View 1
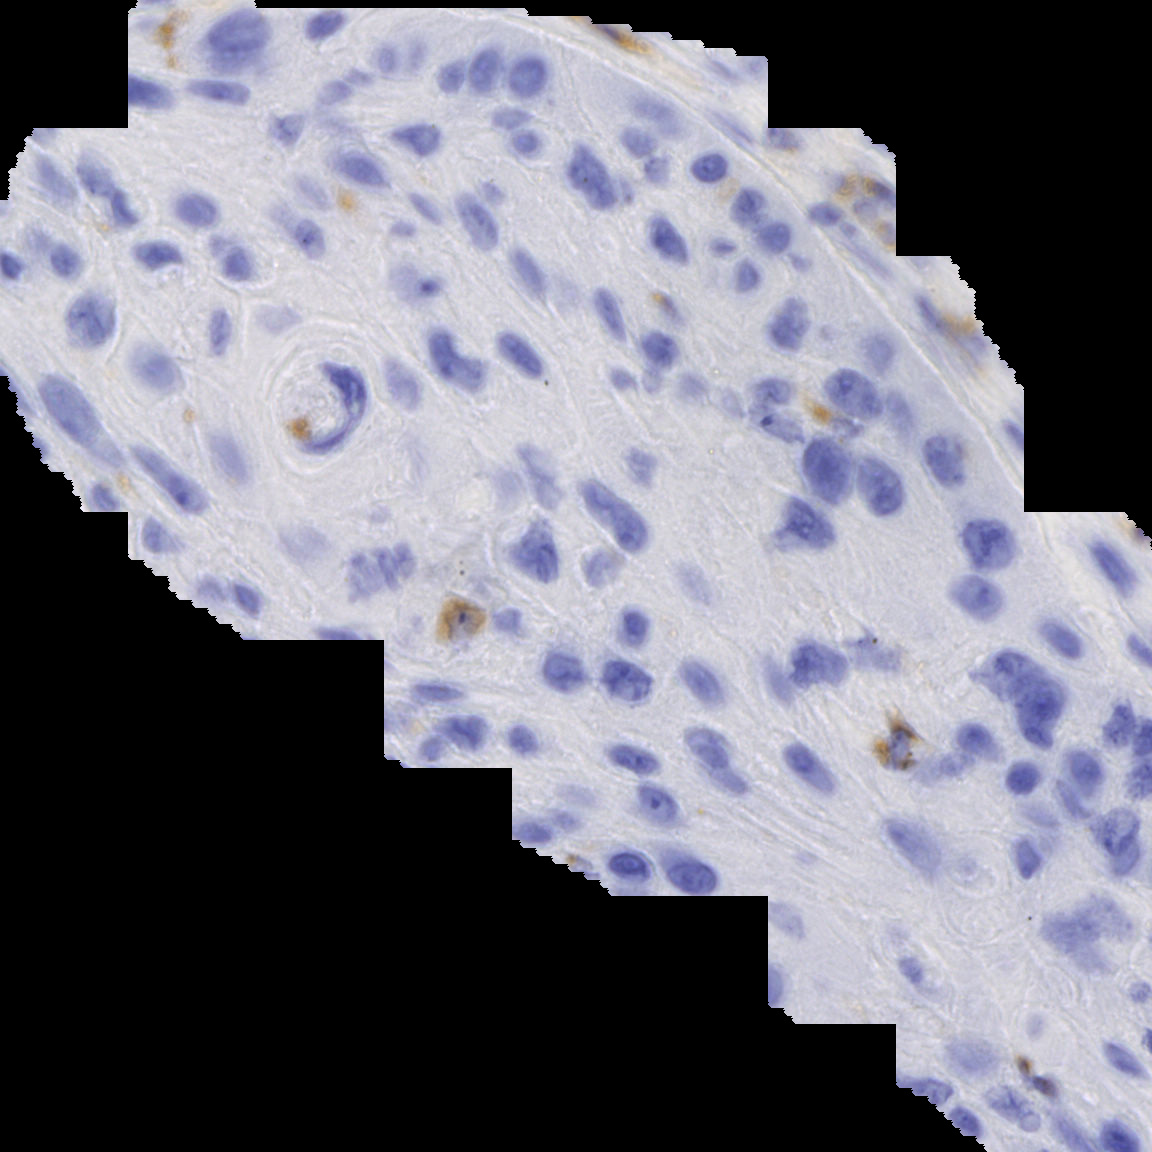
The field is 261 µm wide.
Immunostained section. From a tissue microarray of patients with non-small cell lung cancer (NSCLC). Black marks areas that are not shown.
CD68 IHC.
Tissue type: tumor tissue.
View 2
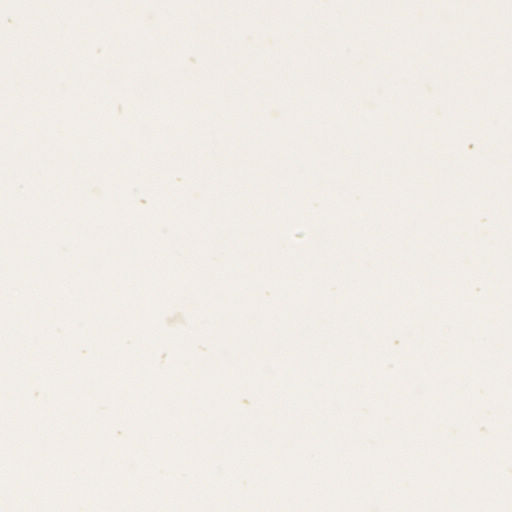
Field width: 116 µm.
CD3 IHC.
Background.
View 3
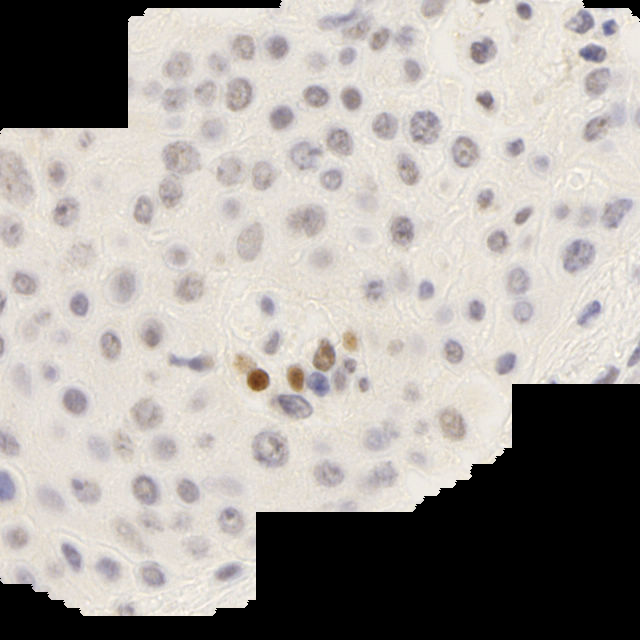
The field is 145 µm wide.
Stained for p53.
Predominantly tumor tissue.
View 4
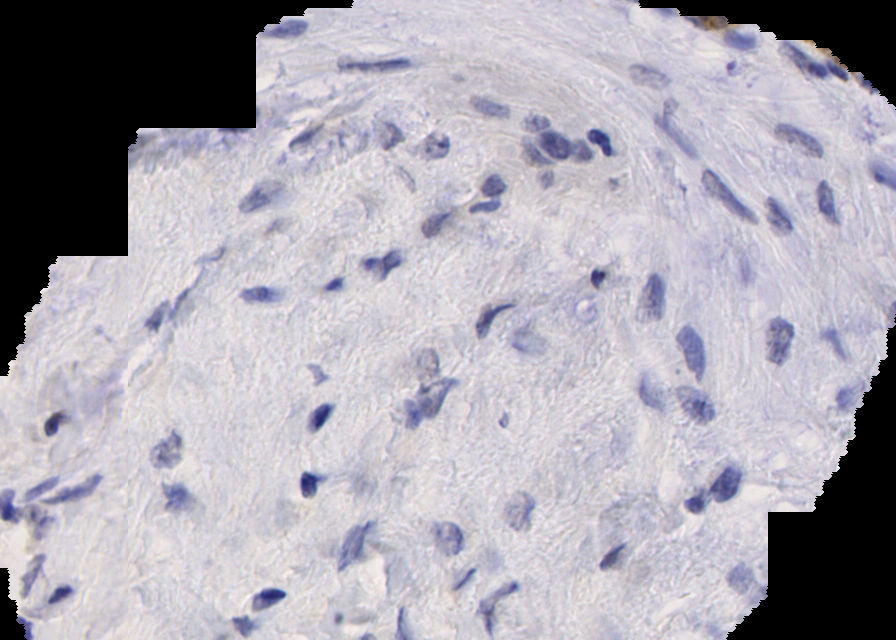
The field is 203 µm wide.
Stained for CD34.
Predominantly stroma.